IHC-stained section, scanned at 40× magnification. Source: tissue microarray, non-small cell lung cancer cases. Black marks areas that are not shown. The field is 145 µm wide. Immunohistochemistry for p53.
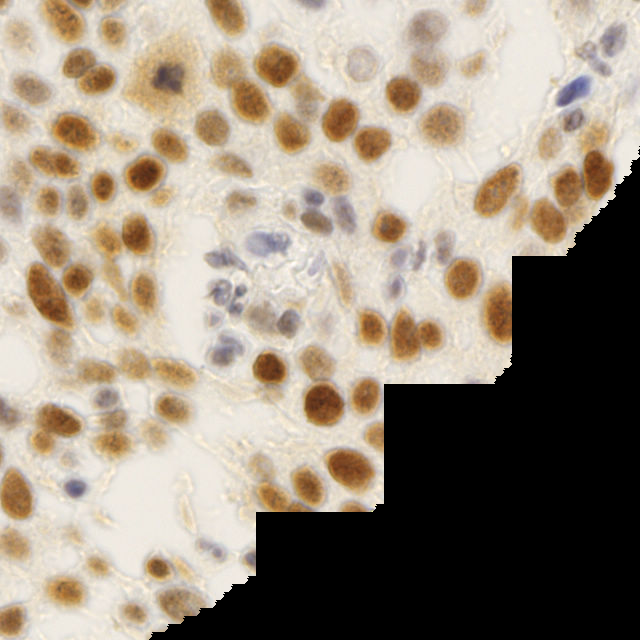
Tissue: tumor